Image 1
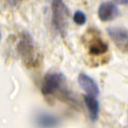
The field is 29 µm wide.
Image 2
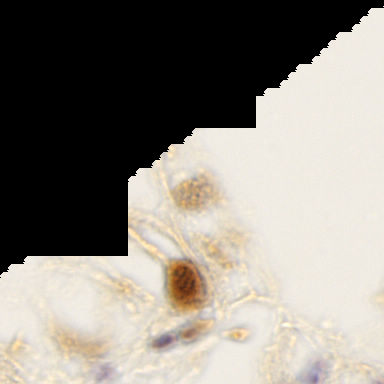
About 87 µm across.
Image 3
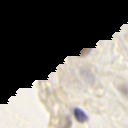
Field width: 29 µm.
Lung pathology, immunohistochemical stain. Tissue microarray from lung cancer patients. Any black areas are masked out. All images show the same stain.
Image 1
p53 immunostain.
Tissue type: alveolar tissue.
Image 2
Tissue type: tumor tissue.
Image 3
The field consists mainly of alveolar tissue.